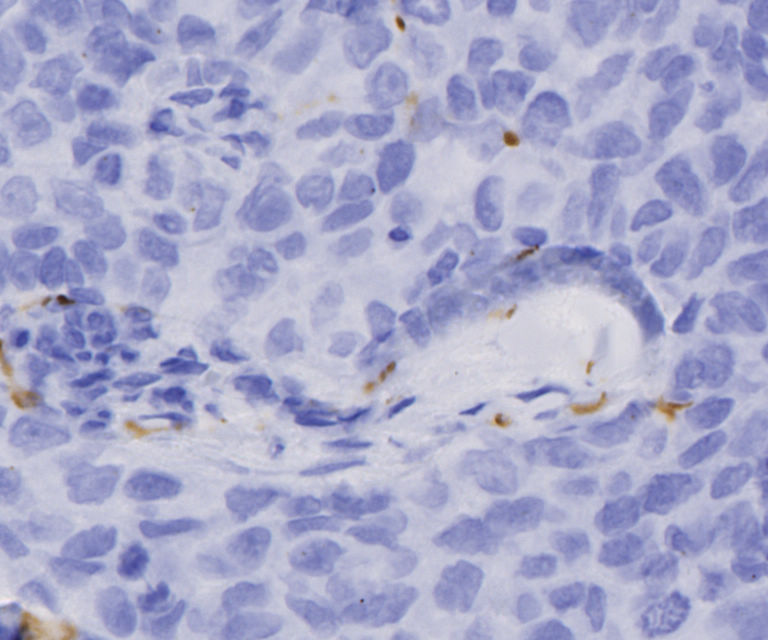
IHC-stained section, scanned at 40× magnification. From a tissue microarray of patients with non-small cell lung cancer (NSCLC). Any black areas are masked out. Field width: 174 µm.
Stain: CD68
Tissue: tumor